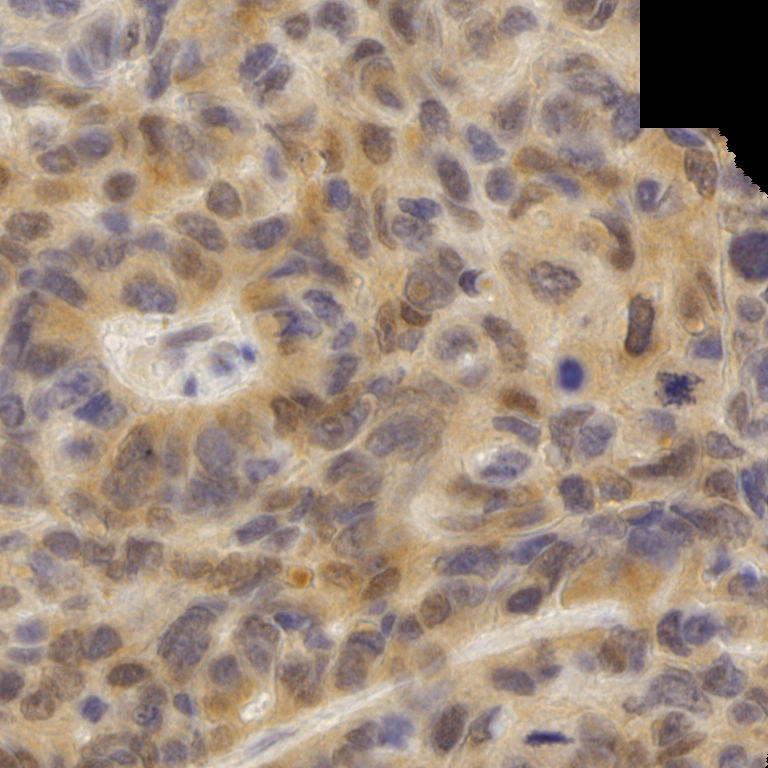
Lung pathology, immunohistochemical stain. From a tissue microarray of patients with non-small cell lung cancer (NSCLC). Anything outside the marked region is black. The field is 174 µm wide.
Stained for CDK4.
This field shows tumor.